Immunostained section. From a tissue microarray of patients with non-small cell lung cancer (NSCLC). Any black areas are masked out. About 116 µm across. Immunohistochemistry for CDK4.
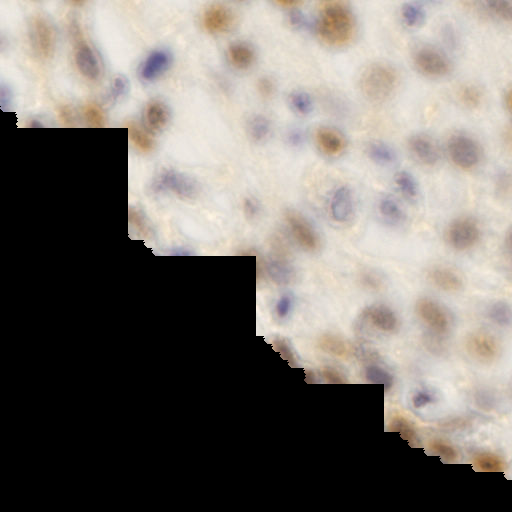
The region was marked as tumor tissue.